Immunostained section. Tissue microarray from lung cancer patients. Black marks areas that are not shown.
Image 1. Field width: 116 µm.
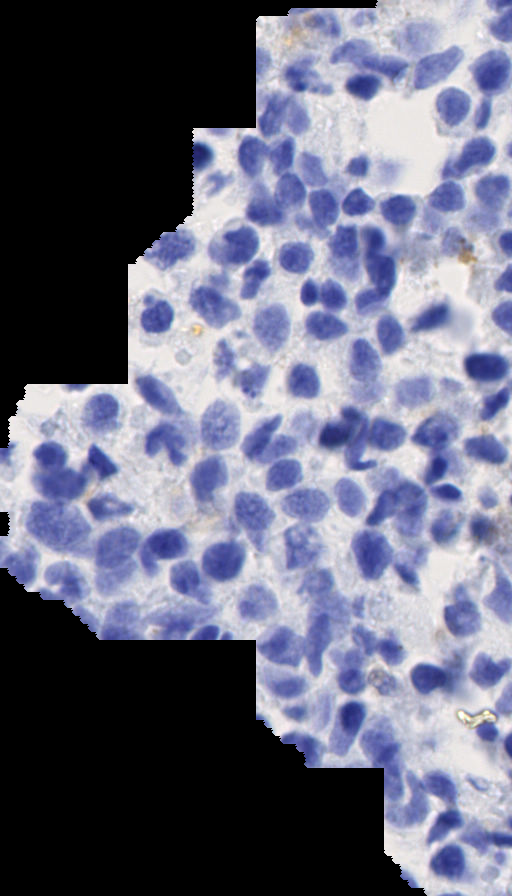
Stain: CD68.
Predominantly tumor.
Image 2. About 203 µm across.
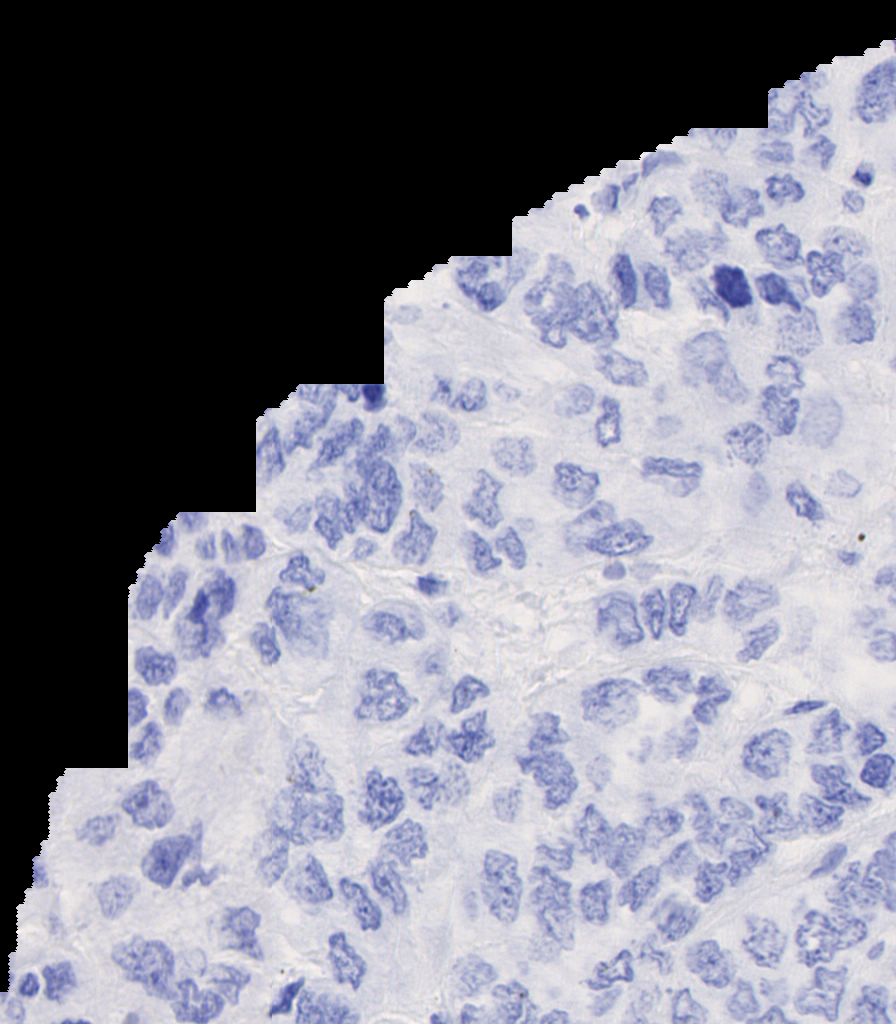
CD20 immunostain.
Predominantly tumor.
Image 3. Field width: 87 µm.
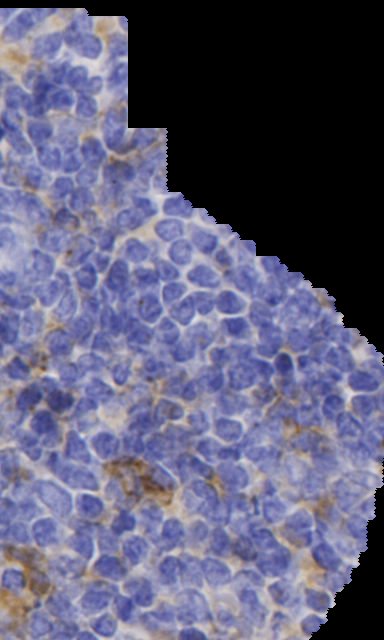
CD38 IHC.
The region was marked as immune cells.
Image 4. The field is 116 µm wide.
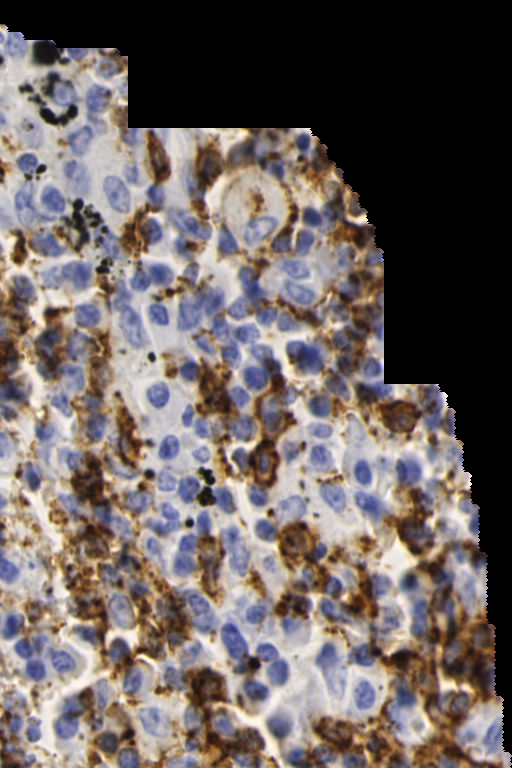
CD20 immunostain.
Predominantly immune cells.